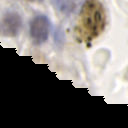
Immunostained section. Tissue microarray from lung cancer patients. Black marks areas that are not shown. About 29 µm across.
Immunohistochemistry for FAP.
This field shows alveolar tissue.